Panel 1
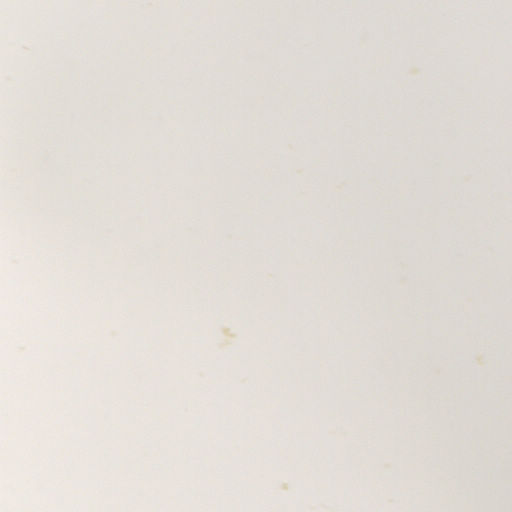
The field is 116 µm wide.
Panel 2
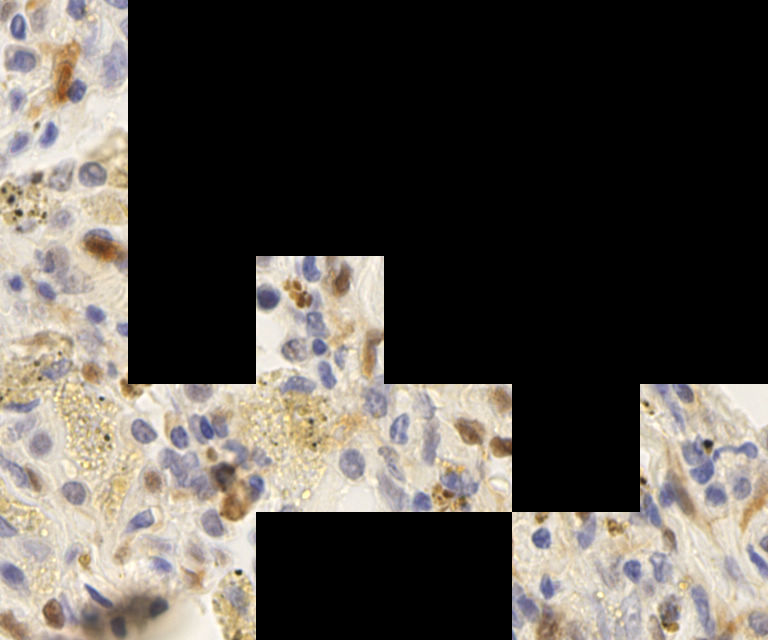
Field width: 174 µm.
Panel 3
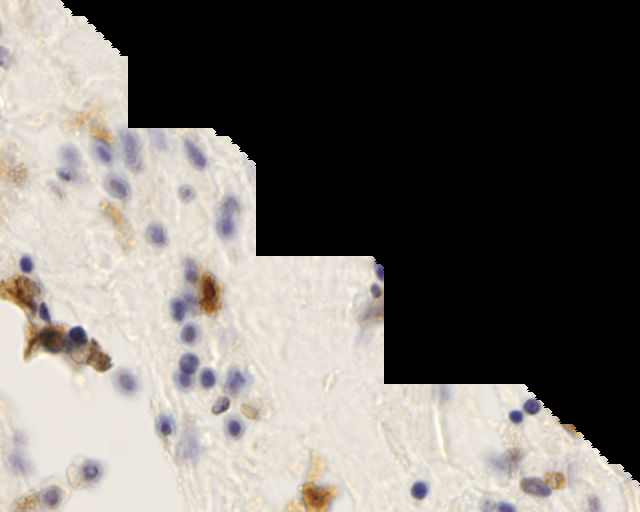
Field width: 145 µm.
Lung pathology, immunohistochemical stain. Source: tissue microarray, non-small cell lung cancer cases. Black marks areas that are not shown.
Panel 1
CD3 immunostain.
Tissue type: background.
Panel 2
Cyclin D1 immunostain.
The region was marked as alveolar tissue.
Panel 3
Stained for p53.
Predominantly stroma.